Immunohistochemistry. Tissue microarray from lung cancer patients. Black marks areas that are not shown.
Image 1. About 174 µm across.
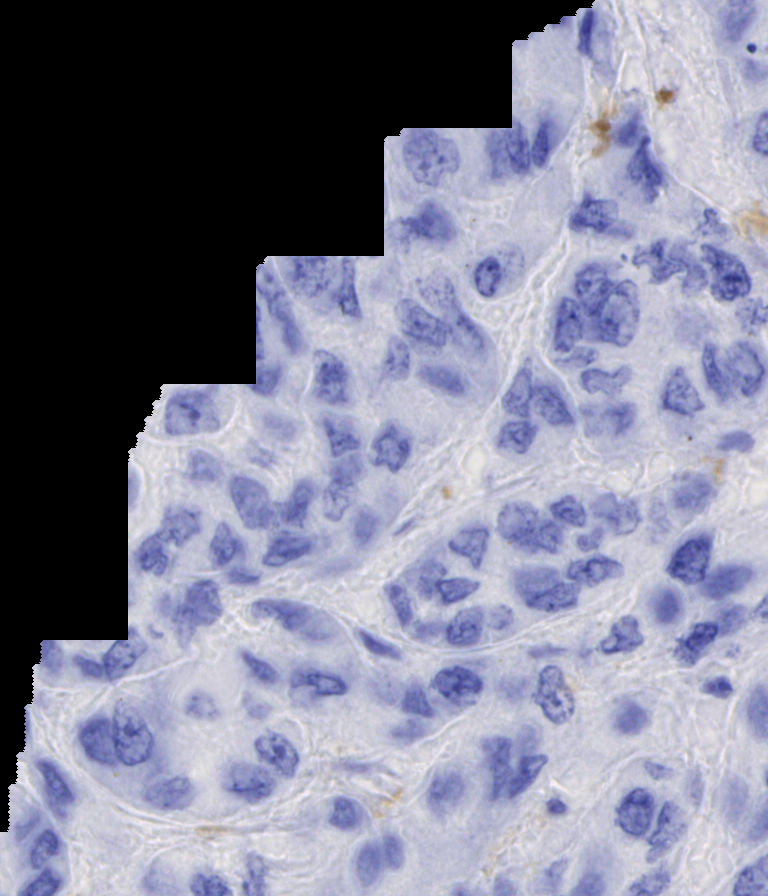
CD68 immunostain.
Predominantly tumor.
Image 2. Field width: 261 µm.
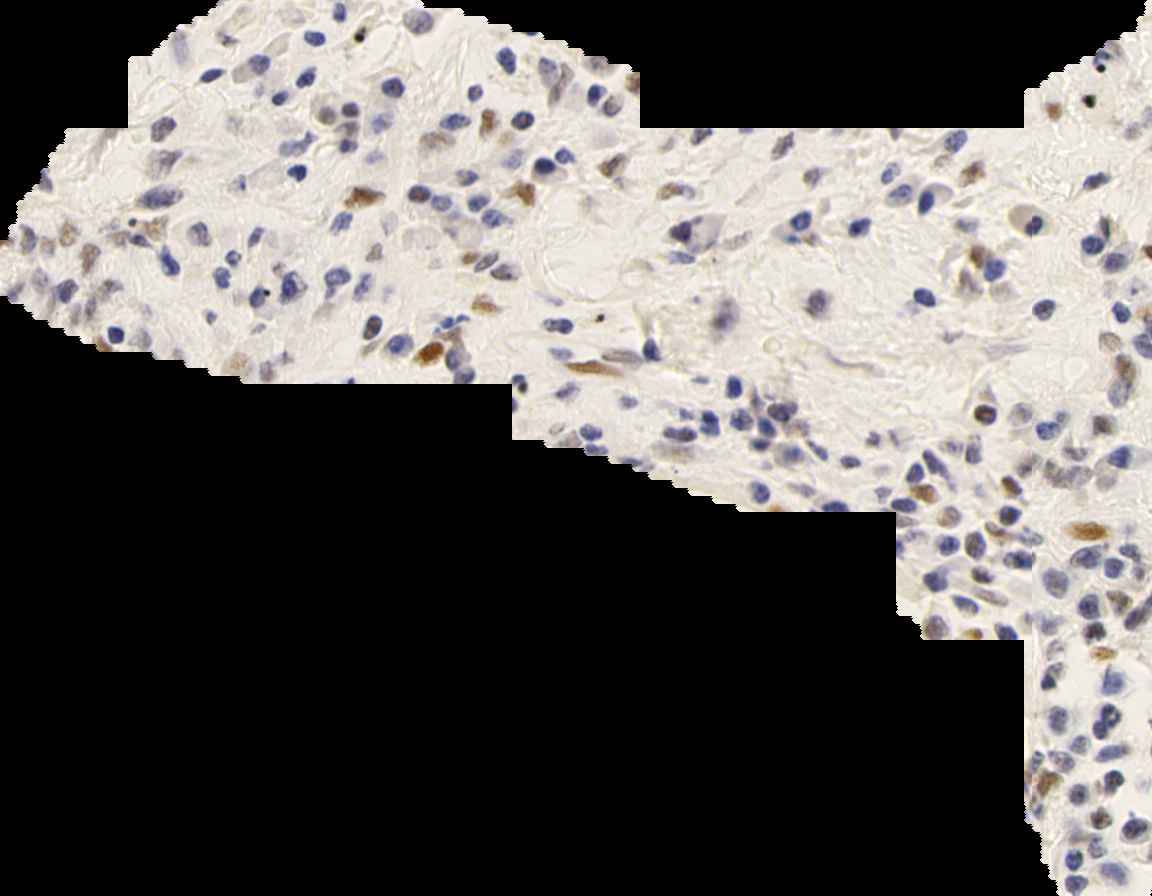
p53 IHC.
The region was marked as stroma.